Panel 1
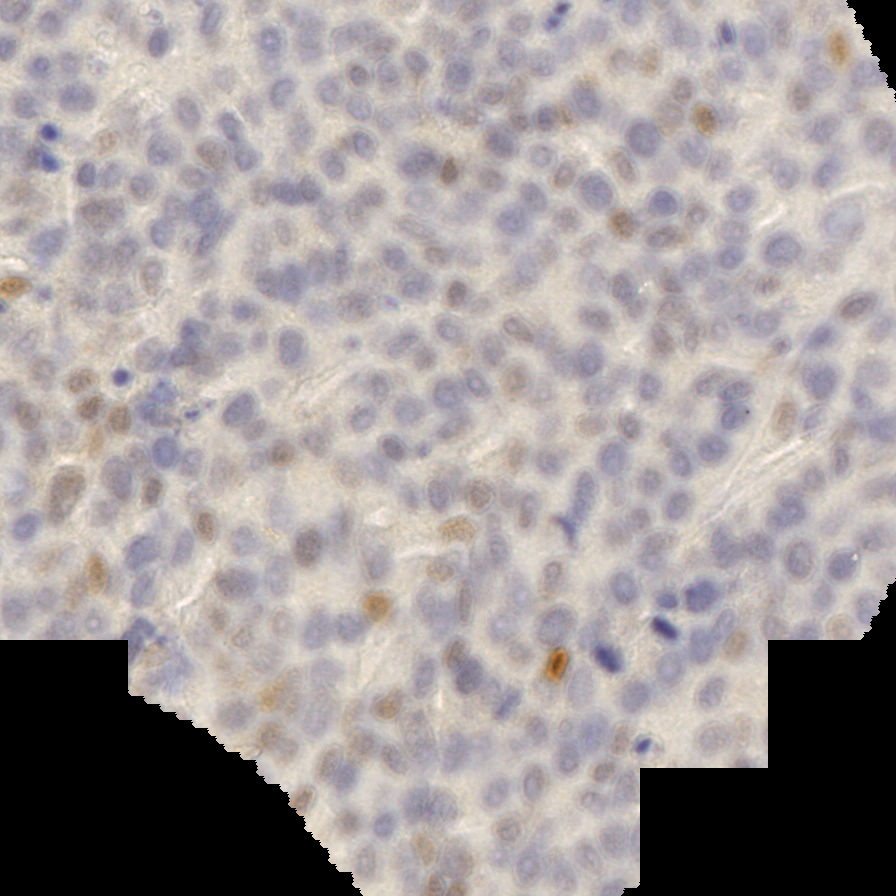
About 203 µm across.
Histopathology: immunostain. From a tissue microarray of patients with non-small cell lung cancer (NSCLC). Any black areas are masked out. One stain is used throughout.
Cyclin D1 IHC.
Tumor.
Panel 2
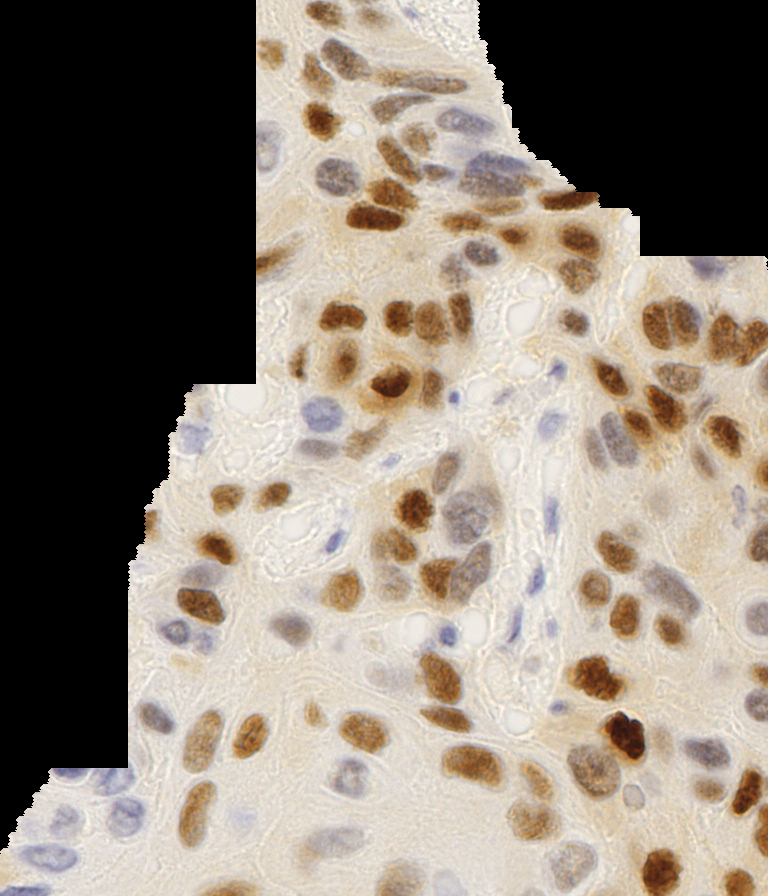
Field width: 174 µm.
Tumor.
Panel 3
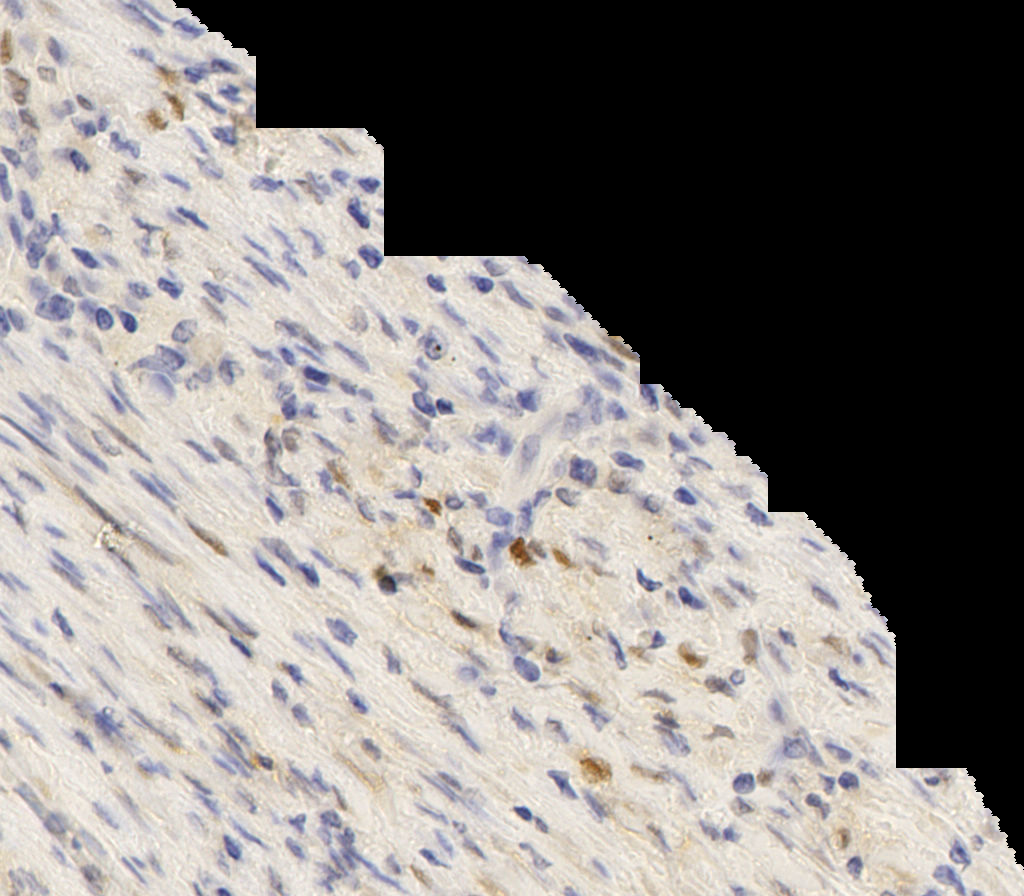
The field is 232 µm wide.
Stroma.